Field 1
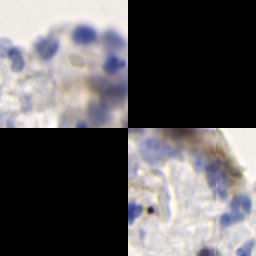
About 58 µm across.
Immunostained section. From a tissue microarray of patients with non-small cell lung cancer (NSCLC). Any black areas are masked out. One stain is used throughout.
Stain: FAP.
The region was marked as alveoli.
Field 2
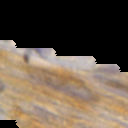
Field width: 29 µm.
This field shows stromal tissue.